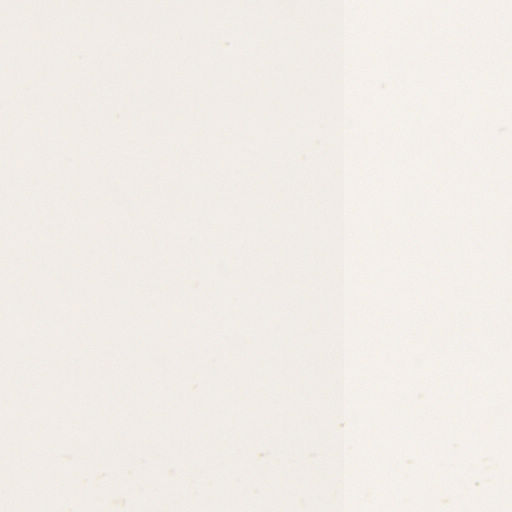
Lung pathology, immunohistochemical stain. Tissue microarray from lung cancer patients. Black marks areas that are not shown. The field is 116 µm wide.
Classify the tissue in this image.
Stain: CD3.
Background.